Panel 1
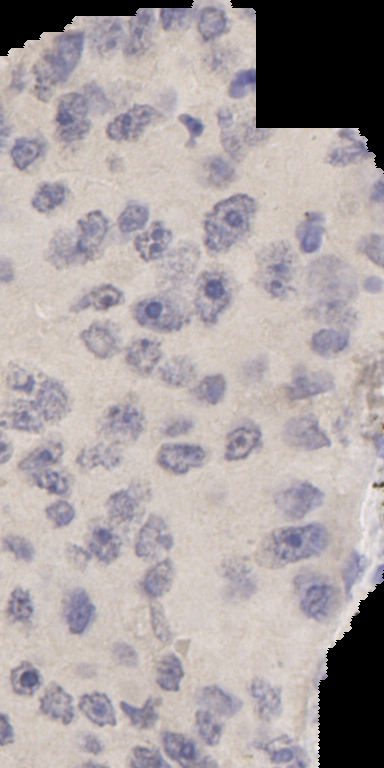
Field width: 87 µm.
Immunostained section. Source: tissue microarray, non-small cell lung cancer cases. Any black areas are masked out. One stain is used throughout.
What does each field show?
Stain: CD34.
Tumor.
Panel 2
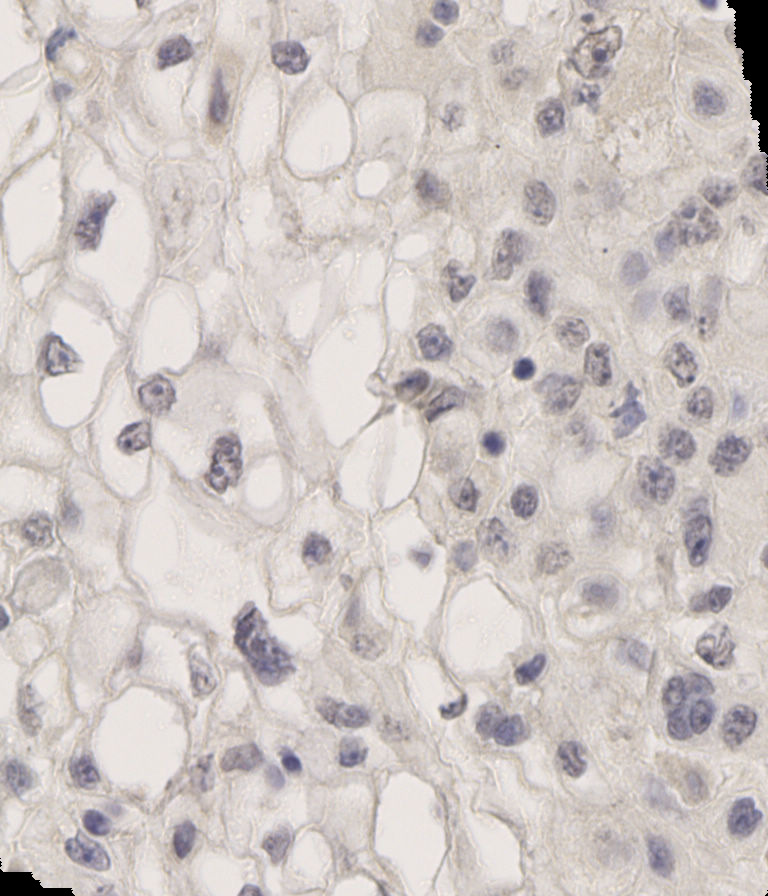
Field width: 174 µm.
Tumor.